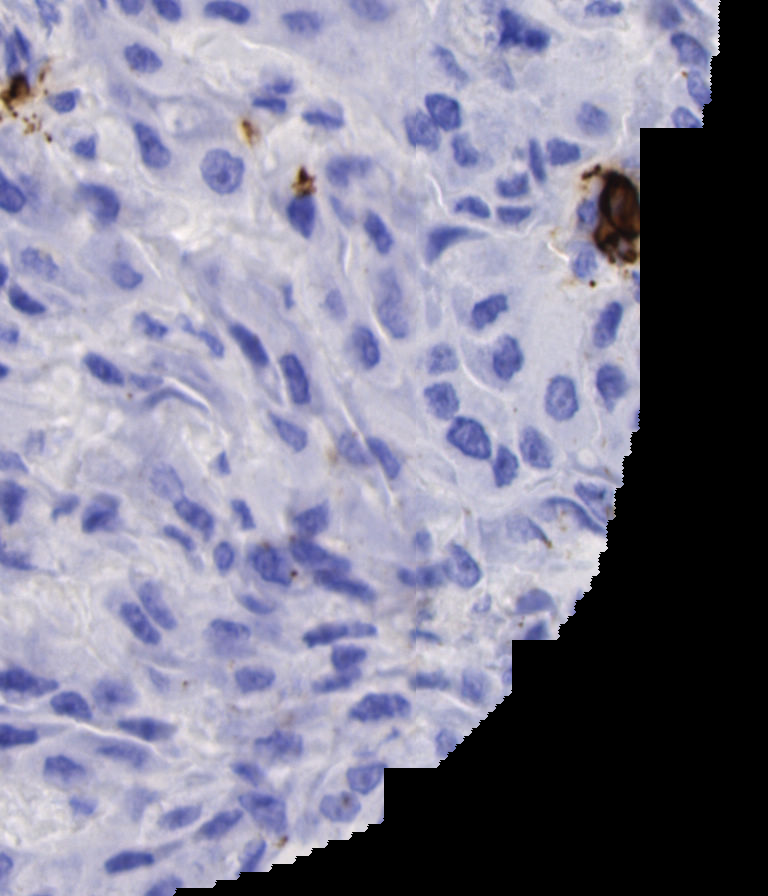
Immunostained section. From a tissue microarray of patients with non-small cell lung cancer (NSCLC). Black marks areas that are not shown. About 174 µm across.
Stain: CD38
Tissue: tumor